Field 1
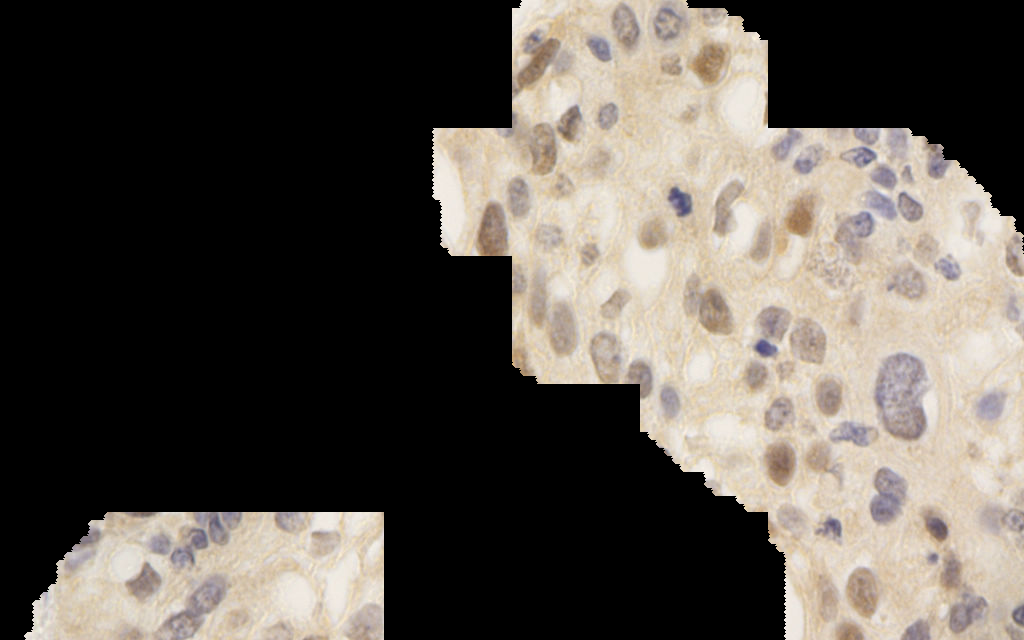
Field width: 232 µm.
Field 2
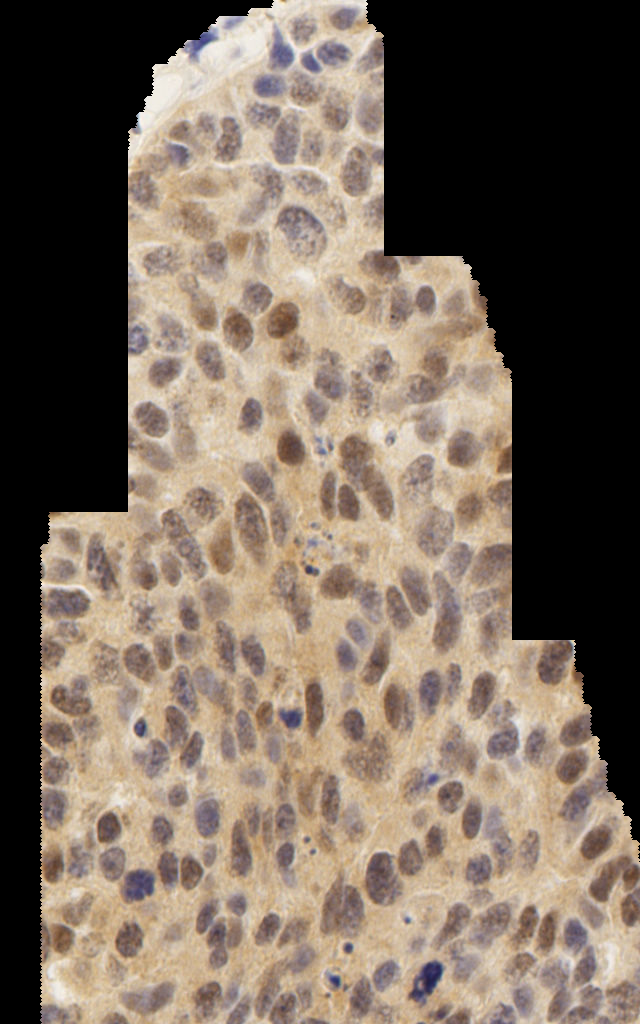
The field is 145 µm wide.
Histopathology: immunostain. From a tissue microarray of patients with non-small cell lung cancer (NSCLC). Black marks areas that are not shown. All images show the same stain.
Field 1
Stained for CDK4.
Predominantly tumor.
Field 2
Tumor.